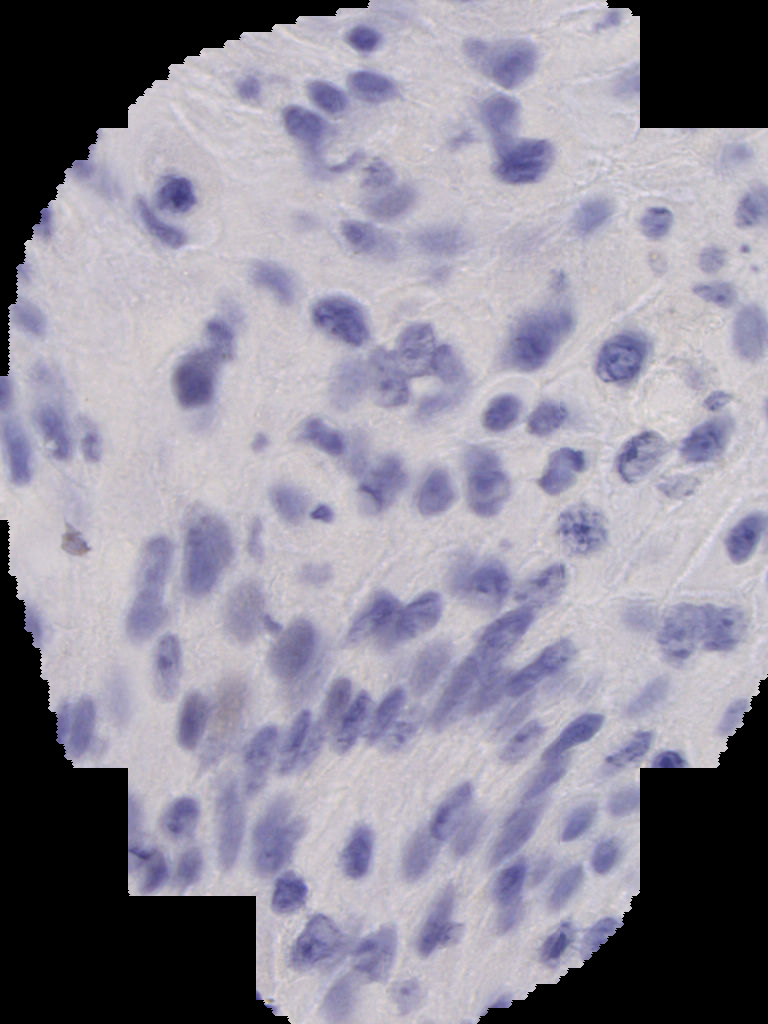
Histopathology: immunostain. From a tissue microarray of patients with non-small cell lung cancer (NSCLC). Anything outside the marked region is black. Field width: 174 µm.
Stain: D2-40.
{"tissue": "tumor"}